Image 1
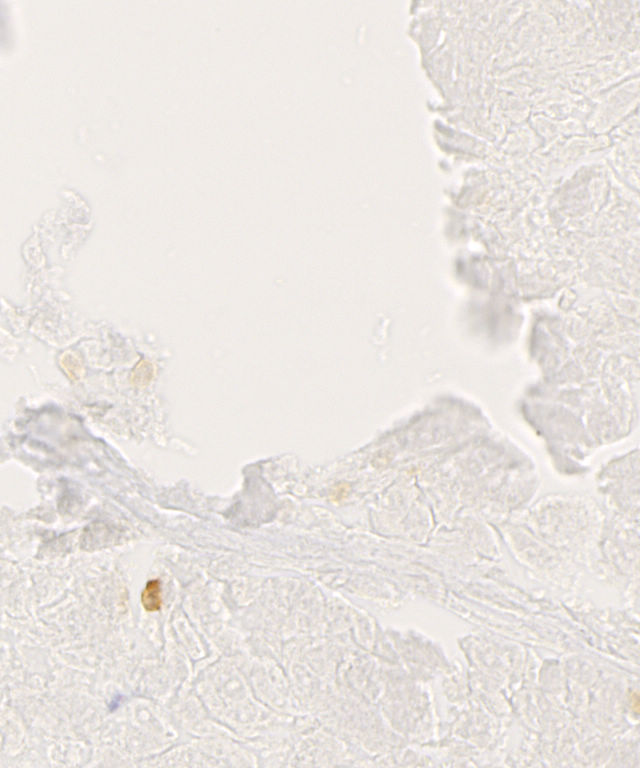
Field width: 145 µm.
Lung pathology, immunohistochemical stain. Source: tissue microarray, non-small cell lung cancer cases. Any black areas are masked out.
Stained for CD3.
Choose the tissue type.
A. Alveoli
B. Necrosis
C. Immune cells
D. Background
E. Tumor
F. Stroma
B. Necrosis
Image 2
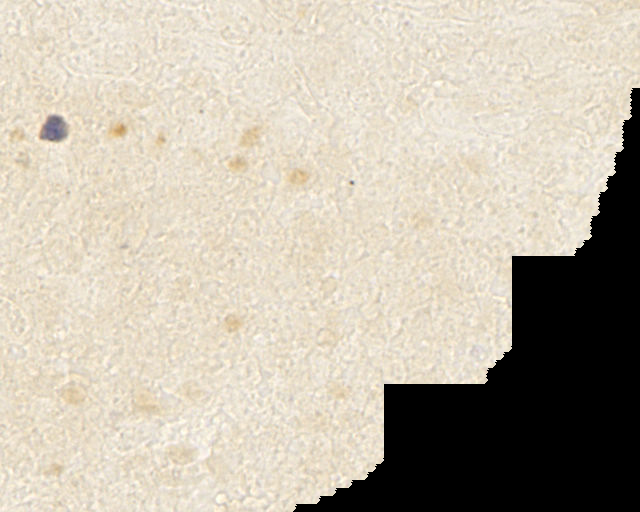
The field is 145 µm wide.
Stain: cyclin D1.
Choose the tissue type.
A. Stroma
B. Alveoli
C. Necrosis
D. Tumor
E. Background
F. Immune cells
C. Necrosis